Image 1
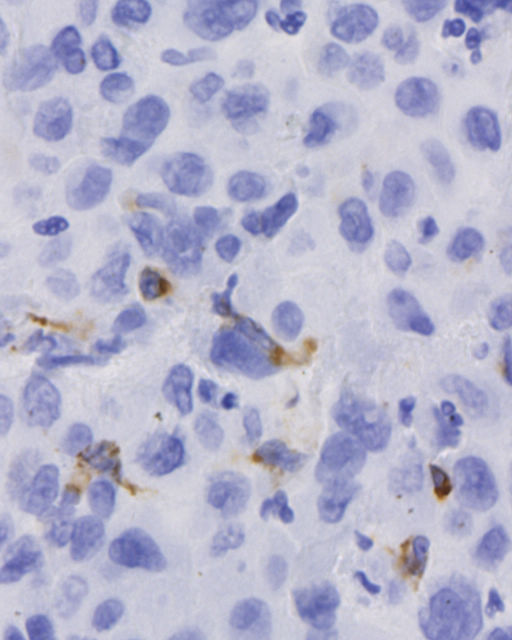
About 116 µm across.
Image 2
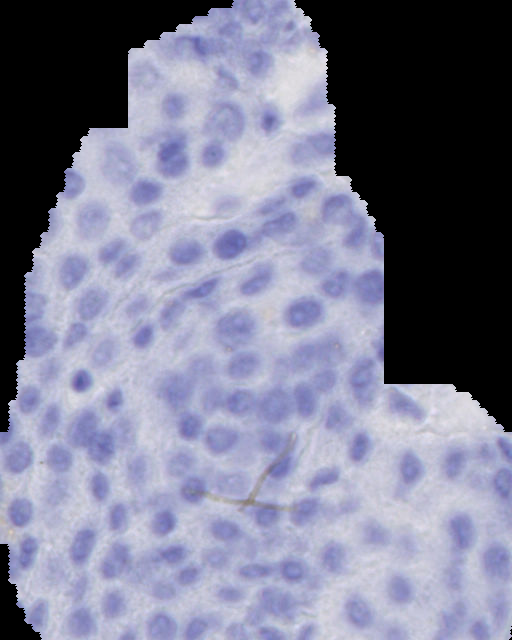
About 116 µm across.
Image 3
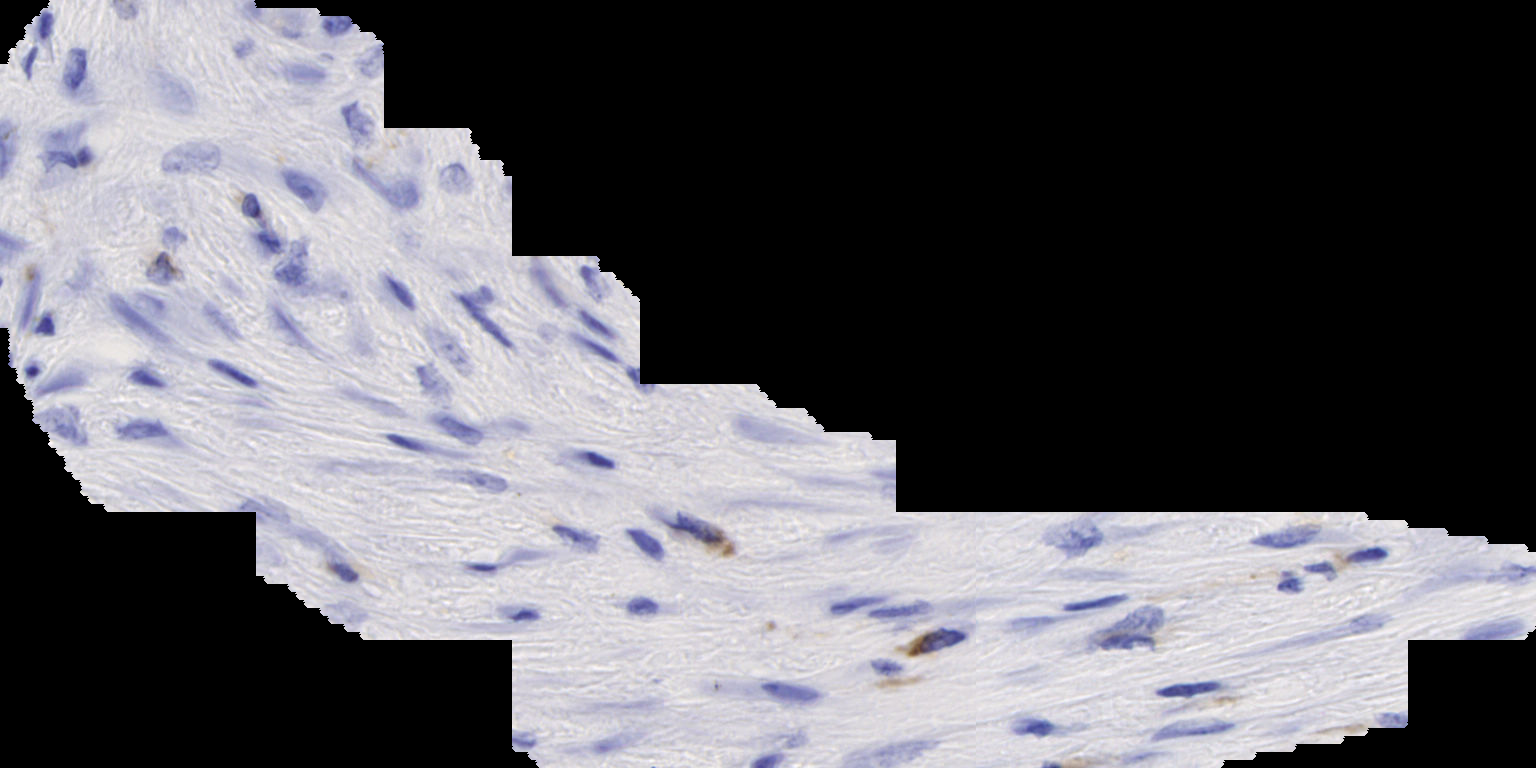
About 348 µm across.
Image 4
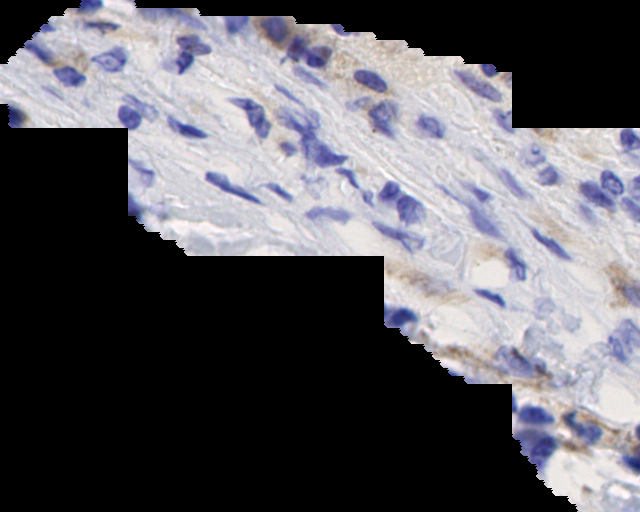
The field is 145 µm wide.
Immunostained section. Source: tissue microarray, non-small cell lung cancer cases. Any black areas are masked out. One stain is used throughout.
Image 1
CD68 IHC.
Tumor cells.
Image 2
Tissue type: tumor cells.
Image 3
This field shows stromal tissue.
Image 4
Predominantly stromal tissue.